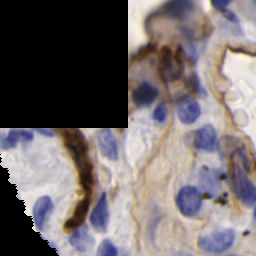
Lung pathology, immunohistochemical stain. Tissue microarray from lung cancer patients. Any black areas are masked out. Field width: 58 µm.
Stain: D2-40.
Tissue type: alveoli.